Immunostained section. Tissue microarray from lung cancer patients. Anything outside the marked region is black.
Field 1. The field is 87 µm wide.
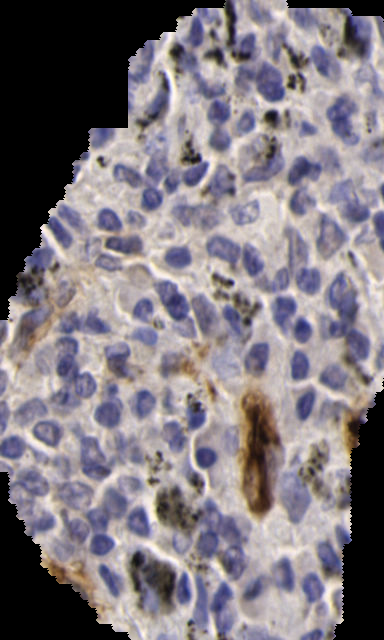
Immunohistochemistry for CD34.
{"tissue": "immune cells"}
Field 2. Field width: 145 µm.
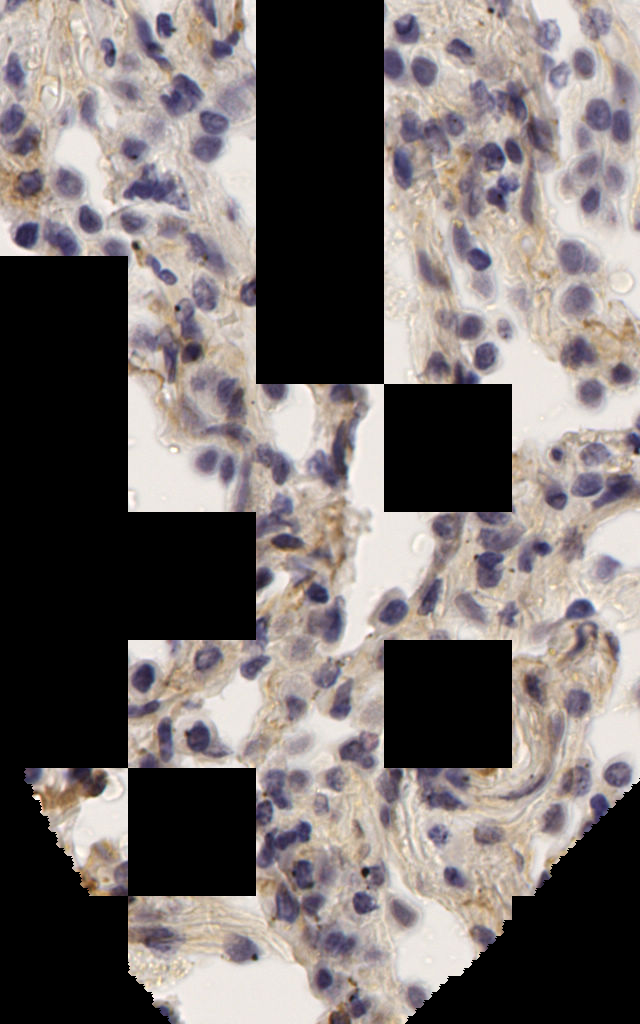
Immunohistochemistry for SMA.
{"tissue": "alveoli"}
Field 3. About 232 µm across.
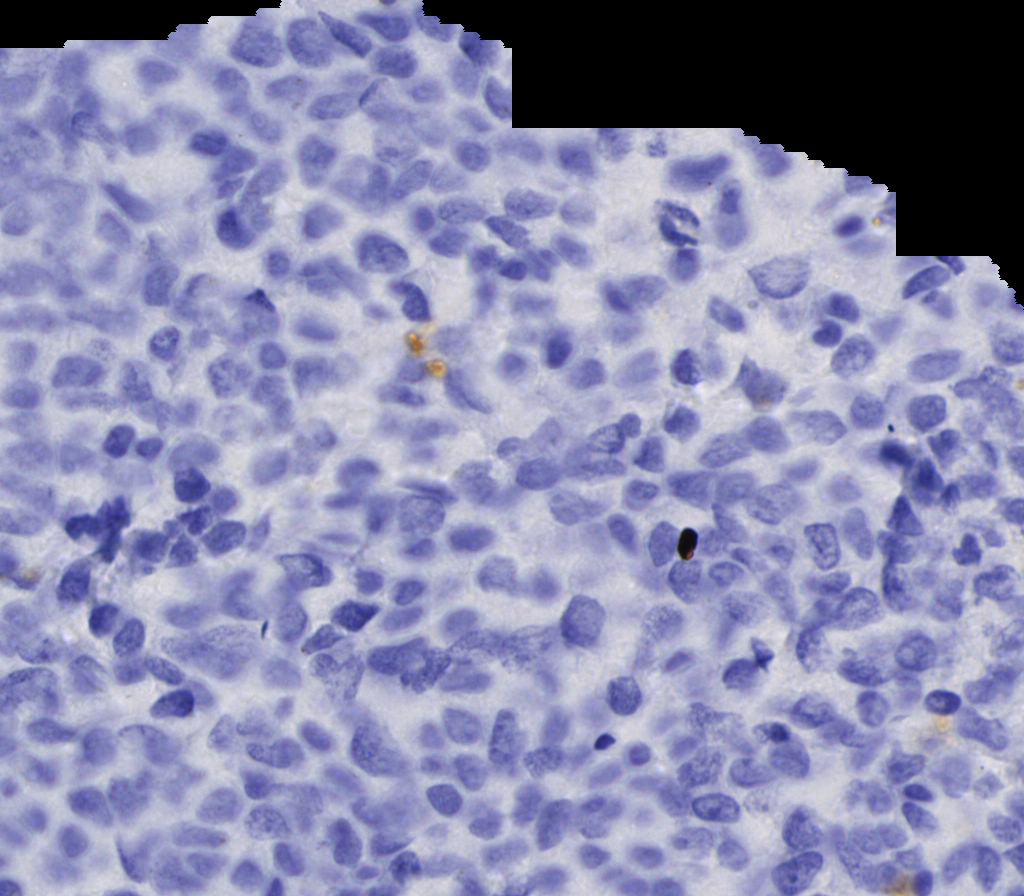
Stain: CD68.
{"tissue": "tumor"}